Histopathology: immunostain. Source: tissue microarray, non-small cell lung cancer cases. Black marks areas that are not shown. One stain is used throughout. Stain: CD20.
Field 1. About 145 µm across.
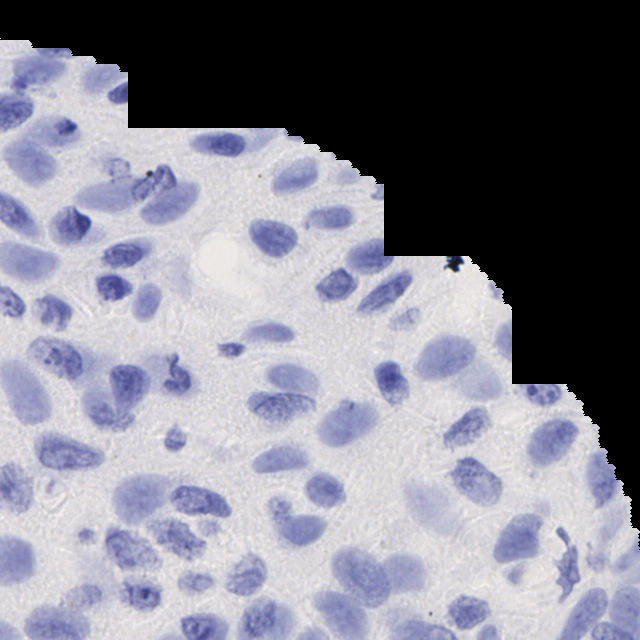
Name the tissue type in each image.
Tumor cells.
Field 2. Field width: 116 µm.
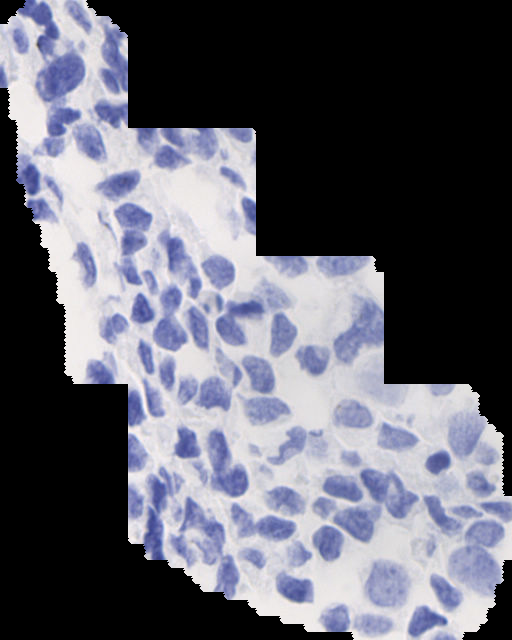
Tumor cells.
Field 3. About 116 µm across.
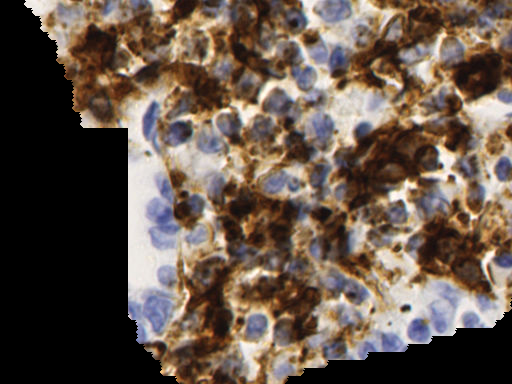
Immune cells.